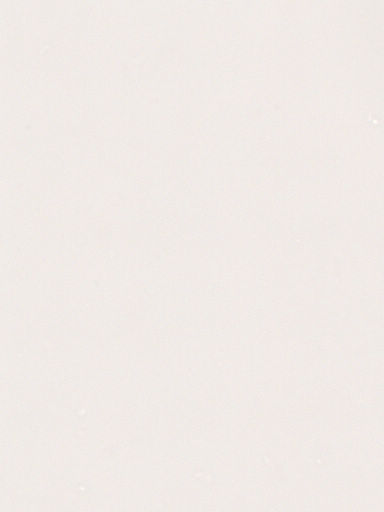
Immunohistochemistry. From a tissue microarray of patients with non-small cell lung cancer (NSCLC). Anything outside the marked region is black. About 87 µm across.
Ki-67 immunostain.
Labeled "background".